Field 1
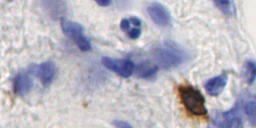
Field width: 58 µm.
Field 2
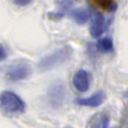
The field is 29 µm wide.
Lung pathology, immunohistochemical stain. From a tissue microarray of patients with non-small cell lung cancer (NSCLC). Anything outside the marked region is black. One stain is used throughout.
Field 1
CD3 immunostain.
The field consists mainly of alveolar tissue.
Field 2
The field consists mainly of alveolar tissue.